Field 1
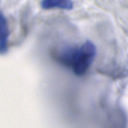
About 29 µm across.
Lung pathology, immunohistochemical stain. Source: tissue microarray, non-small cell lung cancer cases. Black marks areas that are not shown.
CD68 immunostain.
Predominantly alveolar tissue.
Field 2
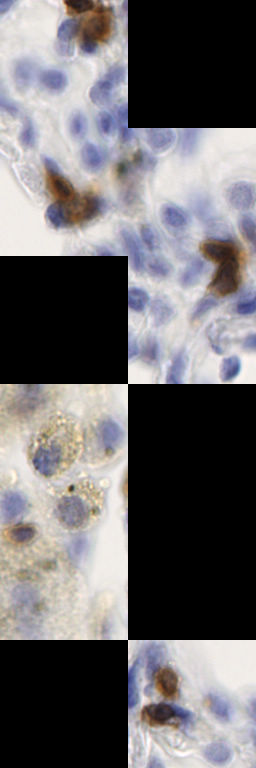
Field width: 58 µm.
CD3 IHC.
The region was marked as alveolar tissue.
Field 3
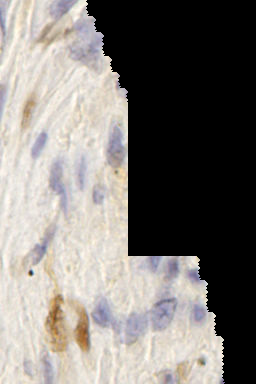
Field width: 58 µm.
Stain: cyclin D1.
Stromal tissue.
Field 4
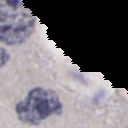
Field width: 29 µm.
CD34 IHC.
Predominantly tumor.